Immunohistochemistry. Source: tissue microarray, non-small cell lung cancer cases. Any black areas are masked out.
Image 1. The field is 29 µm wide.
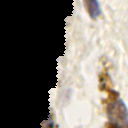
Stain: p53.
The region was marked as alveoli.
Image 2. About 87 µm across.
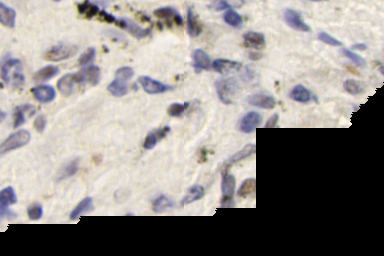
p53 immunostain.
Tissue type: stromal tissue.
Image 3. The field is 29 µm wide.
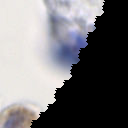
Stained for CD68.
This field shows alveoli.